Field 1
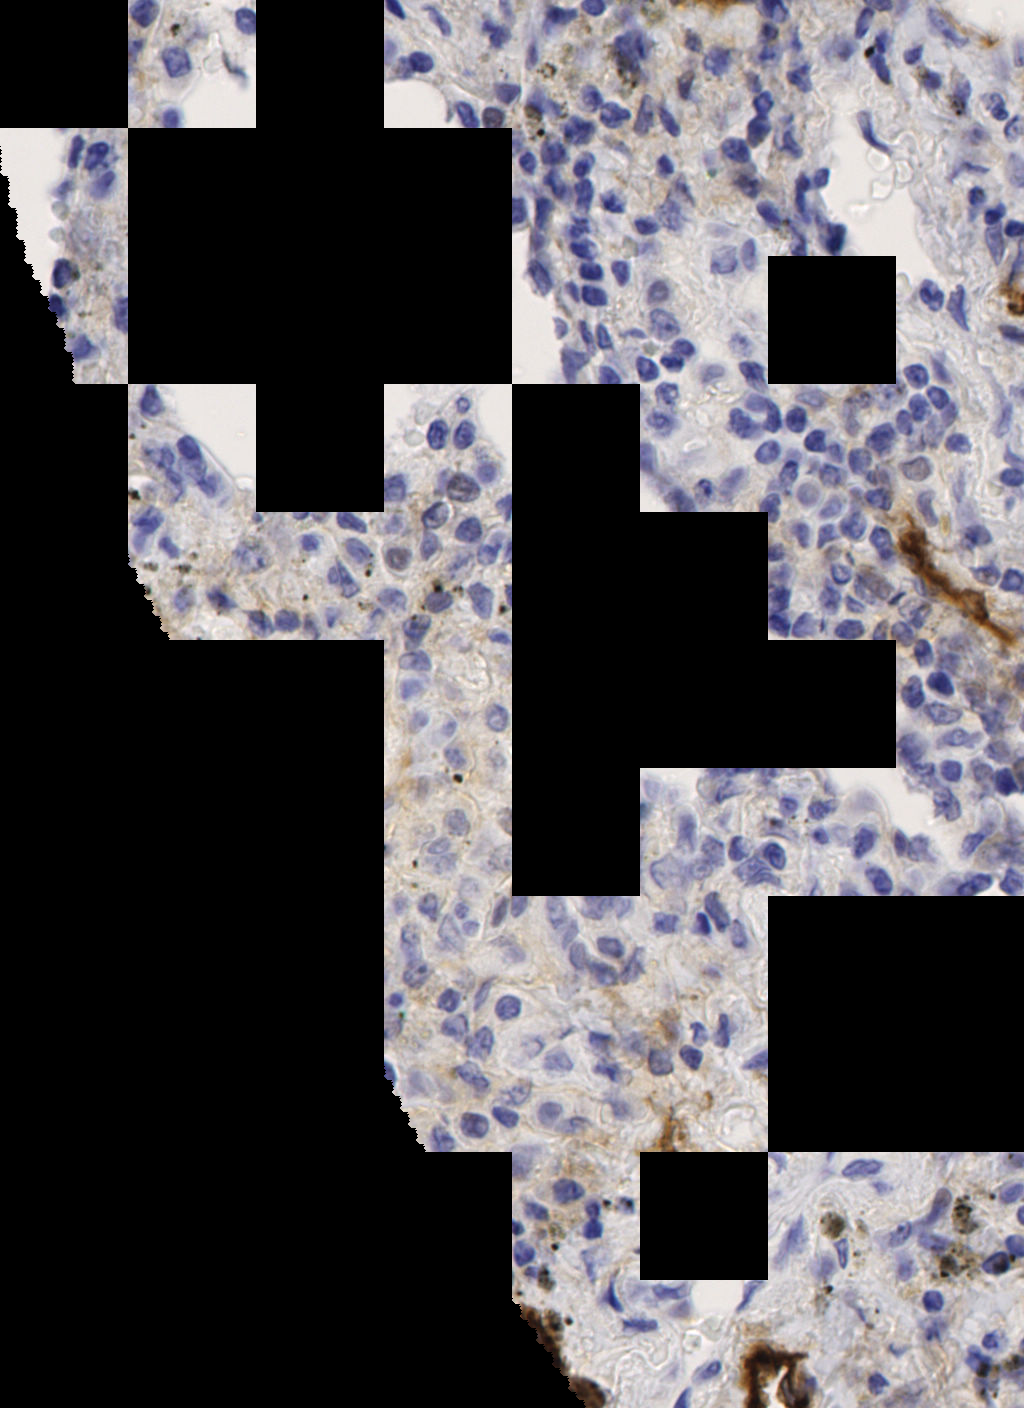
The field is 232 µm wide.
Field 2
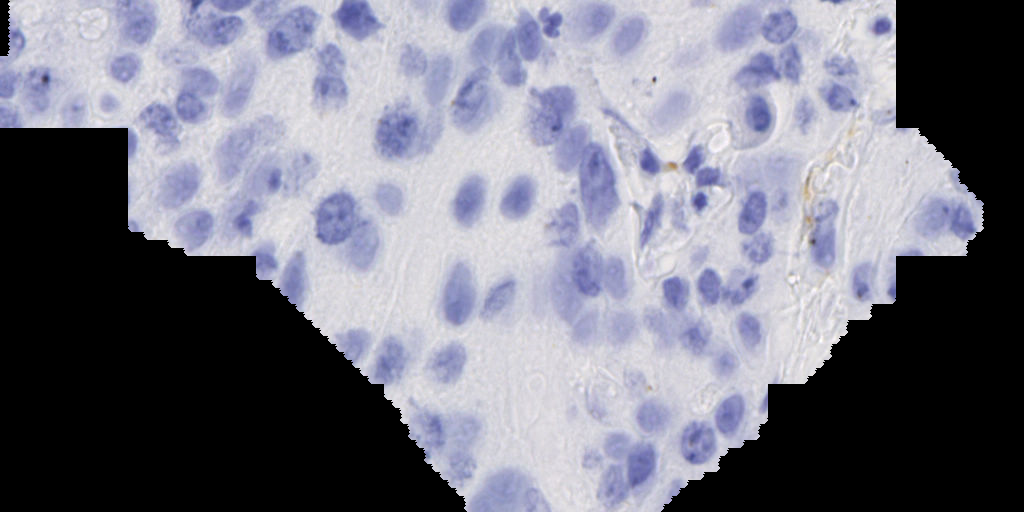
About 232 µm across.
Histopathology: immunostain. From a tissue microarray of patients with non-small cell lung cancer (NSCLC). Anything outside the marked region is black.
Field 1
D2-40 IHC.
Alveoli.
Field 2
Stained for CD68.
Tumor.